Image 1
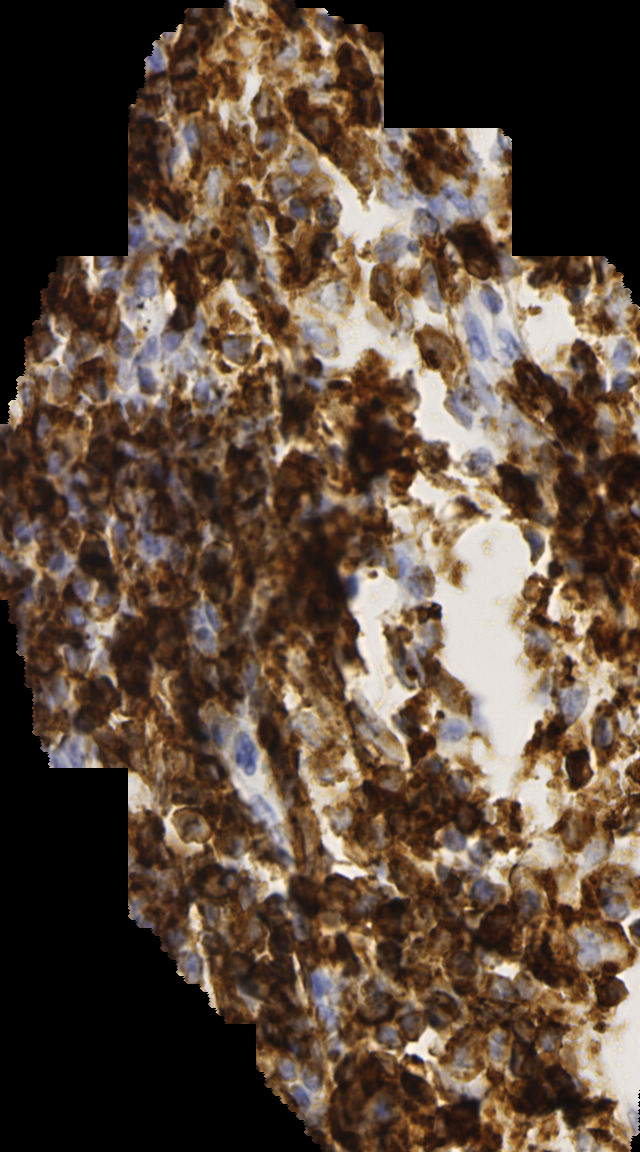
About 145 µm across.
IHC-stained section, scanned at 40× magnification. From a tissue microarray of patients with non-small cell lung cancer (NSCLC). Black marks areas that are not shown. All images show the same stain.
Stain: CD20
Tissue: immune cells
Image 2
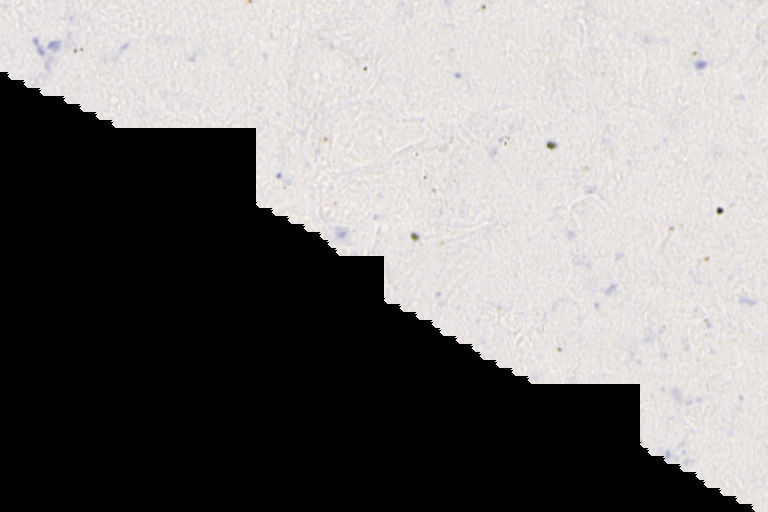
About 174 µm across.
Tissue: necrosis
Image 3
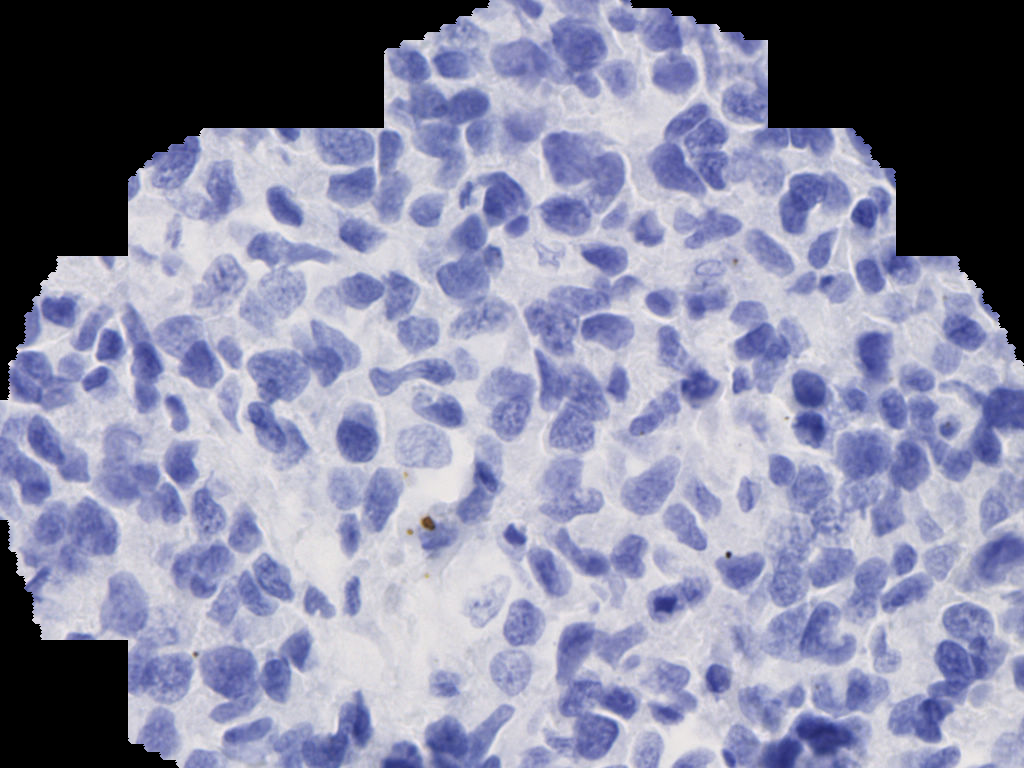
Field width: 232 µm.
Tissue: tumor